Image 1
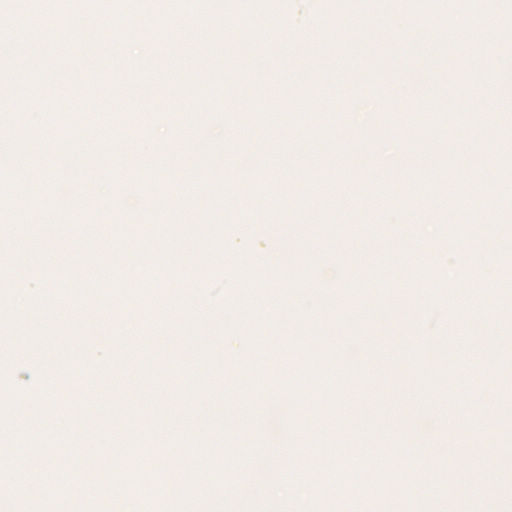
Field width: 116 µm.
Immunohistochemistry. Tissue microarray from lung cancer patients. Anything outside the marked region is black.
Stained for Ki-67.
Labeled "background".
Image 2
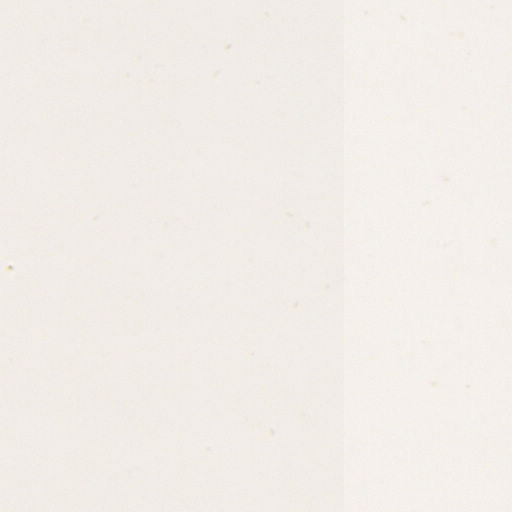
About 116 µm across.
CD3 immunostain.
Tissue type: background.
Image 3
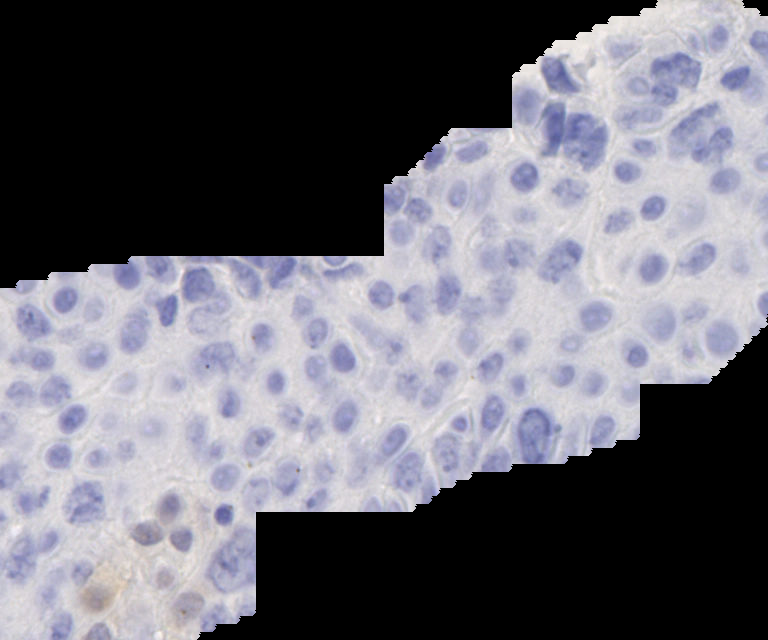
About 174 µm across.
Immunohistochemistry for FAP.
The region was marked as tumor cells.